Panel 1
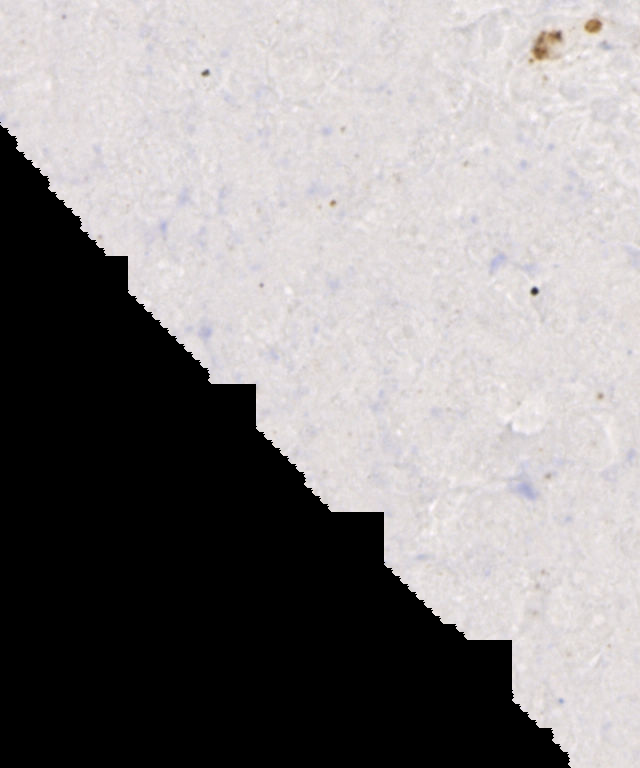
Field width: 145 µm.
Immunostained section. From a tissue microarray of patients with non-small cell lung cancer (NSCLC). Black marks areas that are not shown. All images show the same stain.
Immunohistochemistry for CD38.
{"tissue": "necrosis"}
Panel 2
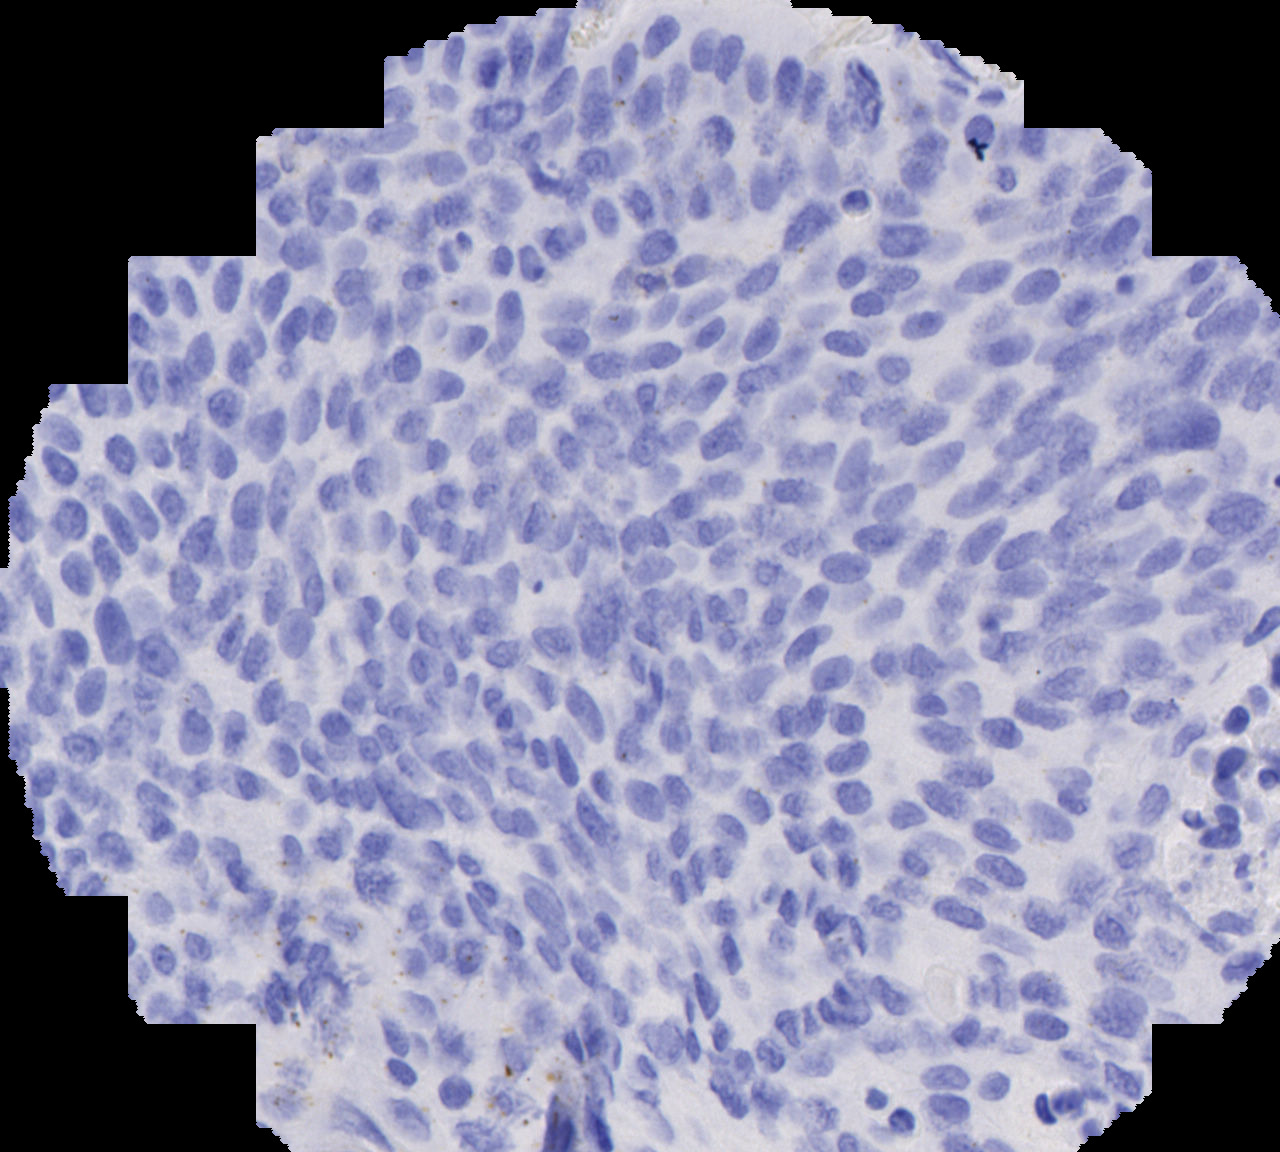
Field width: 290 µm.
{"tissue": "tumor"}